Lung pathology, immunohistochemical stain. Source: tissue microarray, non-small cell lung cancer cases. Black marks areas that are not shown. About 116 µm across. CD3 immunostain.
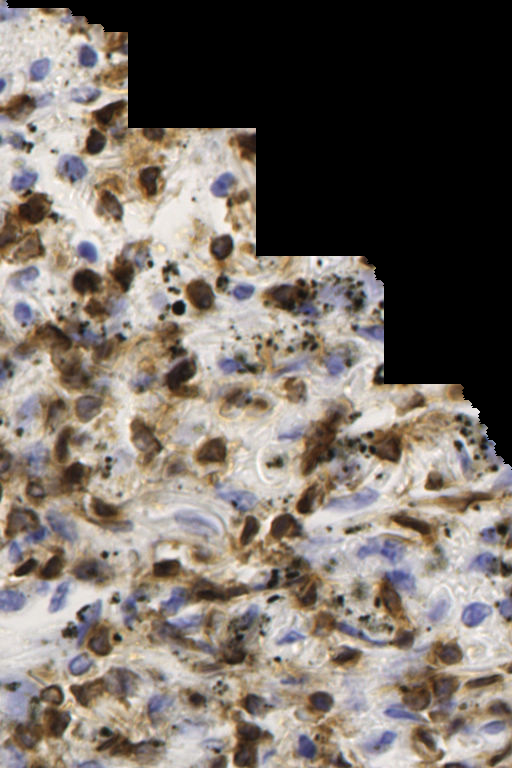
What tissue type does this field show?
Immune cells.